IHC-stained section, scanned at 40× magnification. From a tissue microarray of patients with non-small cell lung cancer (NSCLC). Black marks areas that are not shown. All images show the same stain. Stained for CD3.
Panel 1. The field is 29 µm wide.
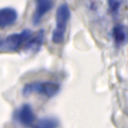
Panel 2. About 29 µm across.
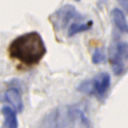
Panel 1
The region was marked as alveoli.
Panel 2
Predominantly alveoli.